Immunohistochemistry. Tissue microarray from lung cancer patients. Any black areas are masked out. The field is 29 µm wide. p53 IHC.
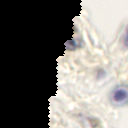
Tissue: alveoli